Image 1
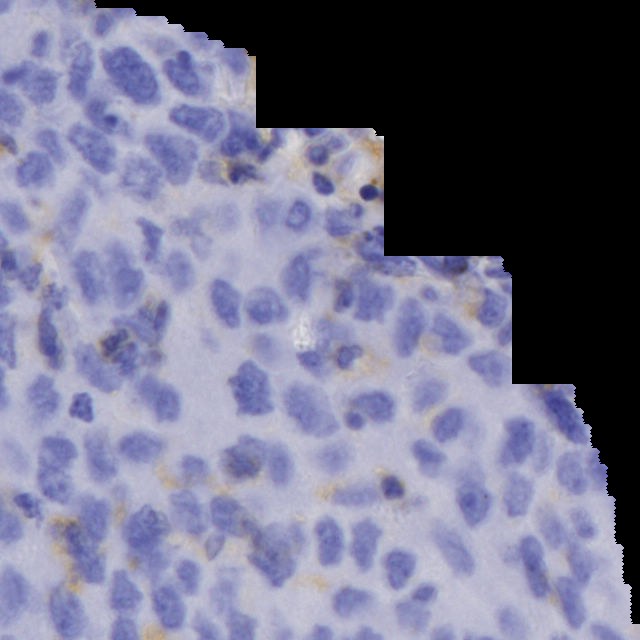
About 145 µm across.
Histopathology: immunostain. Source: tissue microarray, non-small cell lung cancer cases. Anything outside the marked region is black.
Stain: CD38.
The field consists mainly of tumor.
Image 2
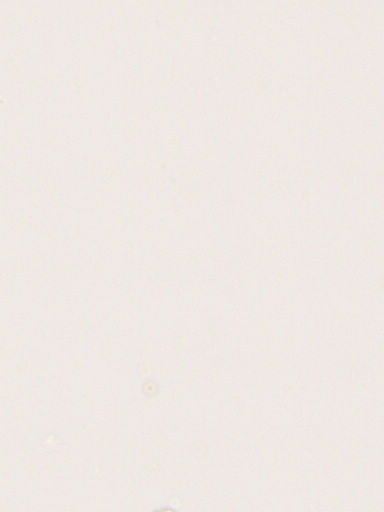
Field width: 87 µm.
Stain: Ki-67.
Background.
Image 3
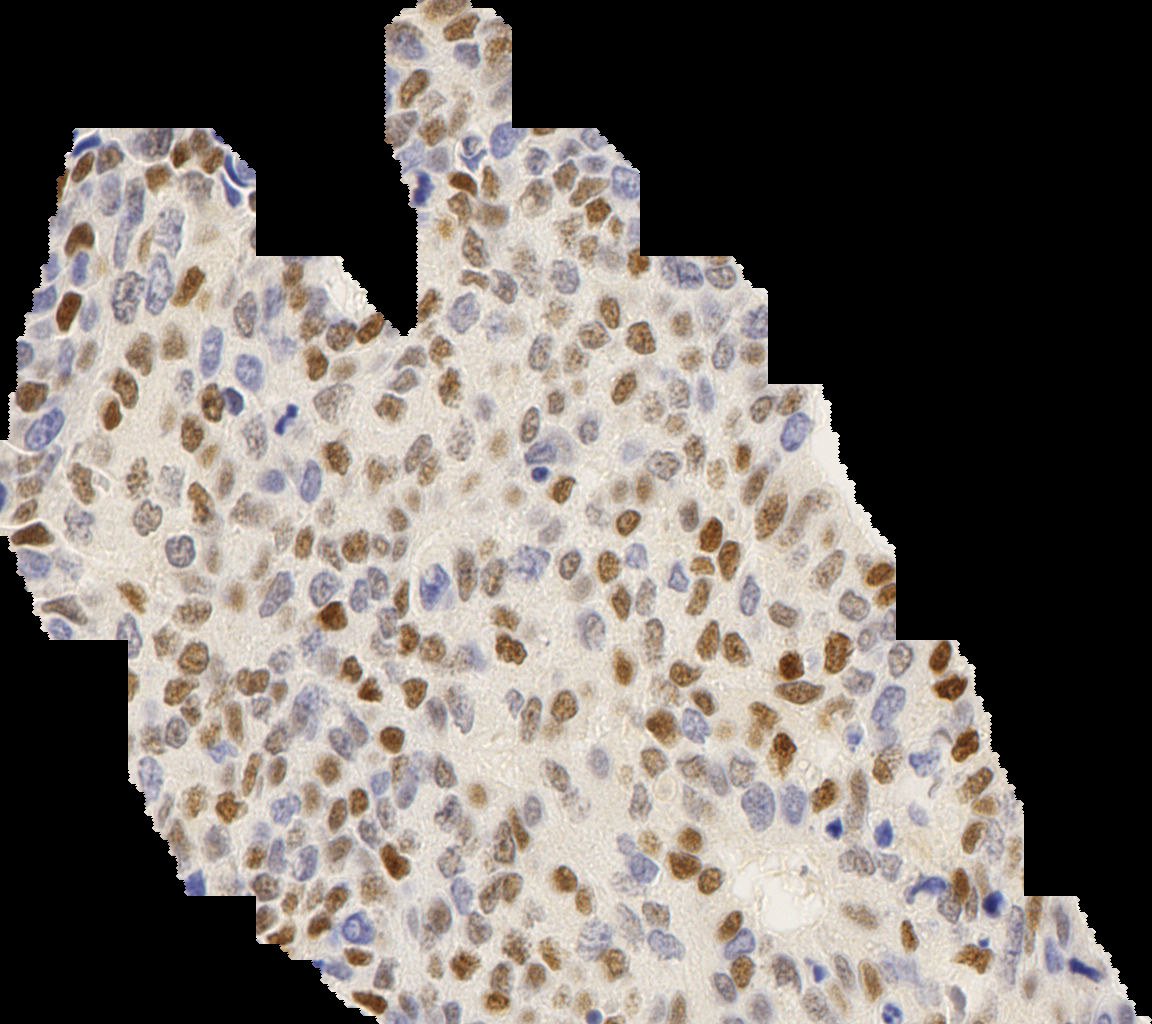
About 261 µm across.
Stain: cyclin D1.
The region was marked as tumor.
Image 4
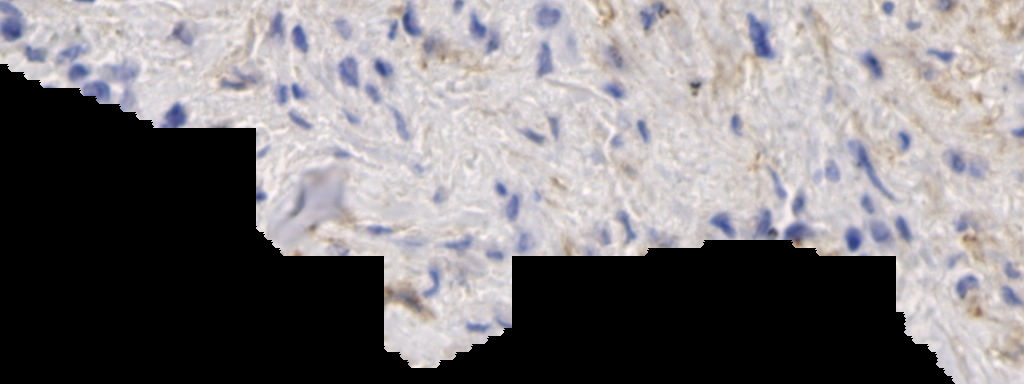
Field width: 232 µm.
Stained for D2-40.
Stroma.